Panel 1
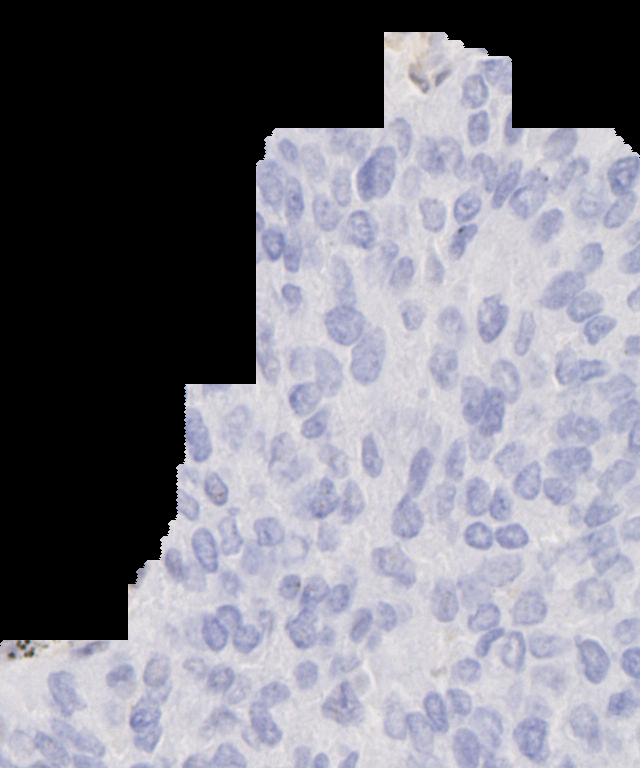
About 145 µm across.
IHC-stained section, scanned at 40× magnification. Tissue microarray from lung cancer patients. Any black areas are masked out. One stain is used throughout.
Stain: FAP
Tissue: tumor
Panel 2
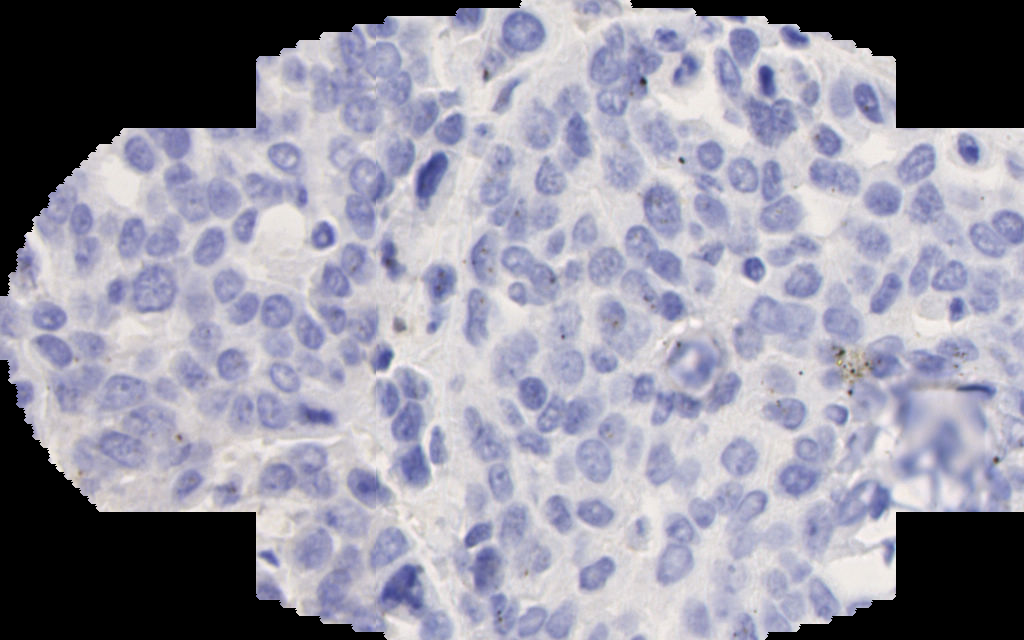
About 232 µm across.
Tissue: tumor